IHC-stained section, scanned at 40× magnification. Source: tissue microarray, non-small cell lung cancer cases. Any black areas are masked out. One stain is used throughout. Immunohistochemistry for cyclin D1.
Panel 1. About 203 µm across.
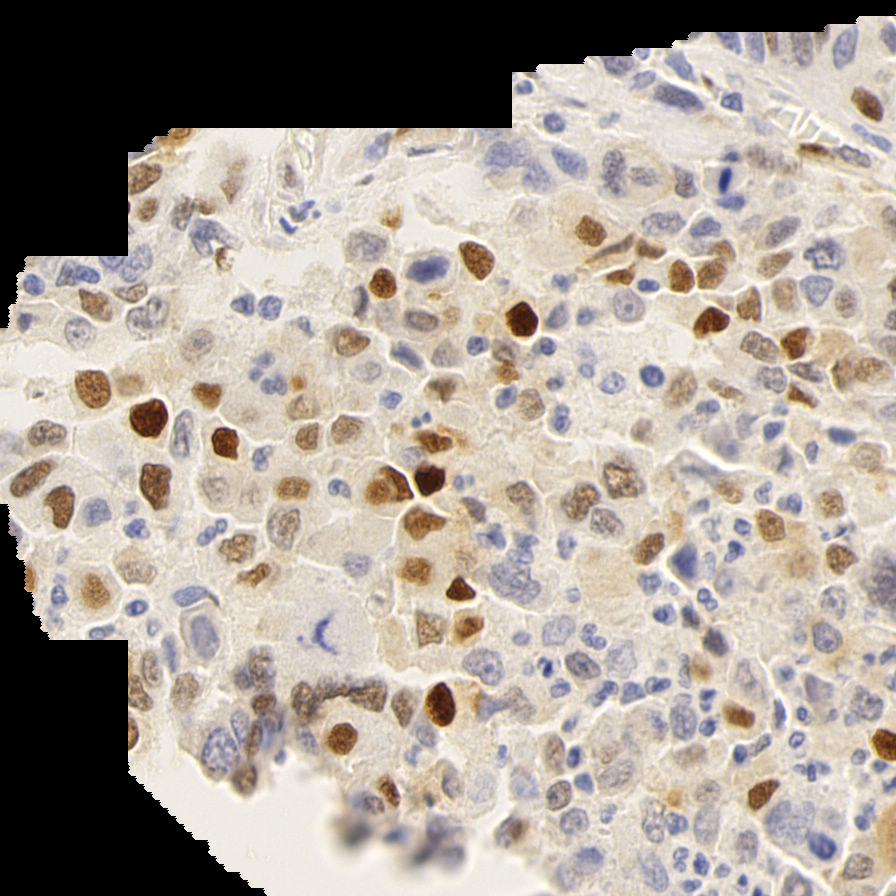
{"tissue": "tumor"}
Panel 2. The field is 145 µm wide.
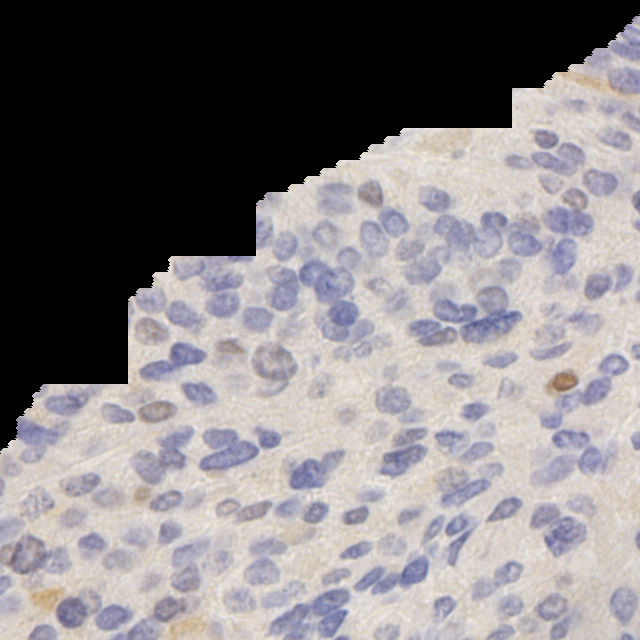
{"tissue": "tumor"}
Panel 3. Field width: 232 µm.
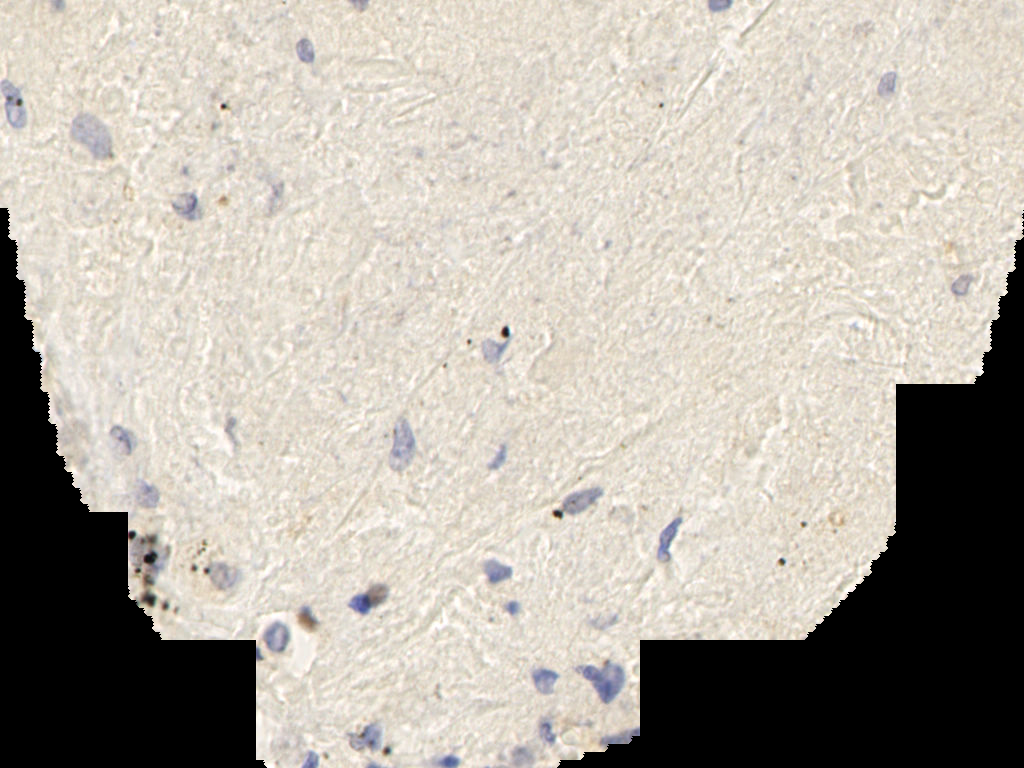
{"tissue": "necrosis"}